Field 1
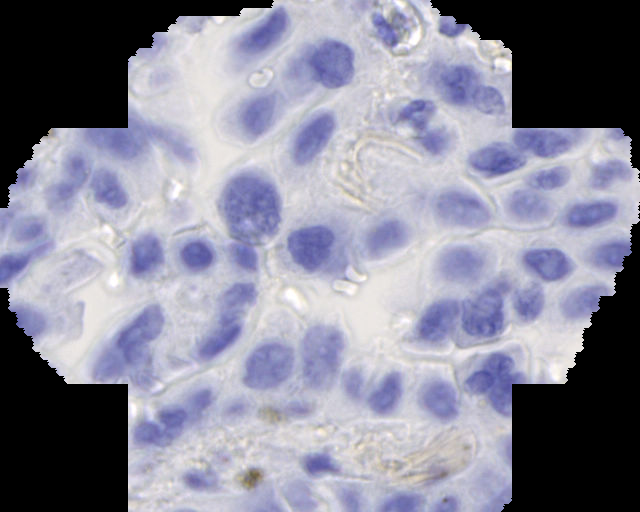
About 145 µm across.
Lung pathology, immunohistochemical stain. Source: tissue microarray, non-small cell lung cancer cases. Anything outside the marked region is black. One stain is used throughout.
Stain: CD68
Tissue: tumor
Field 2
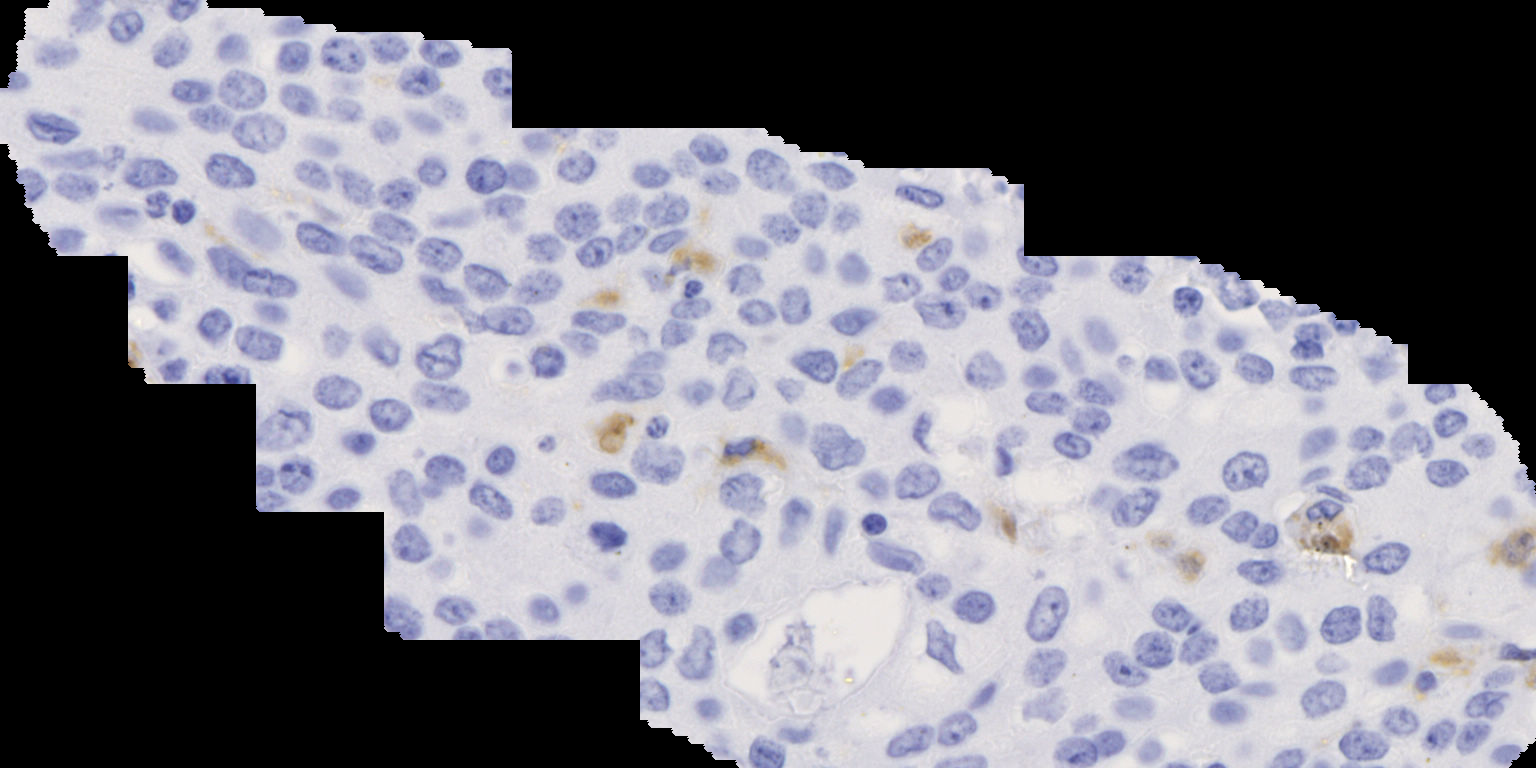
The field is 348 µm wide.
Tissue: tumor
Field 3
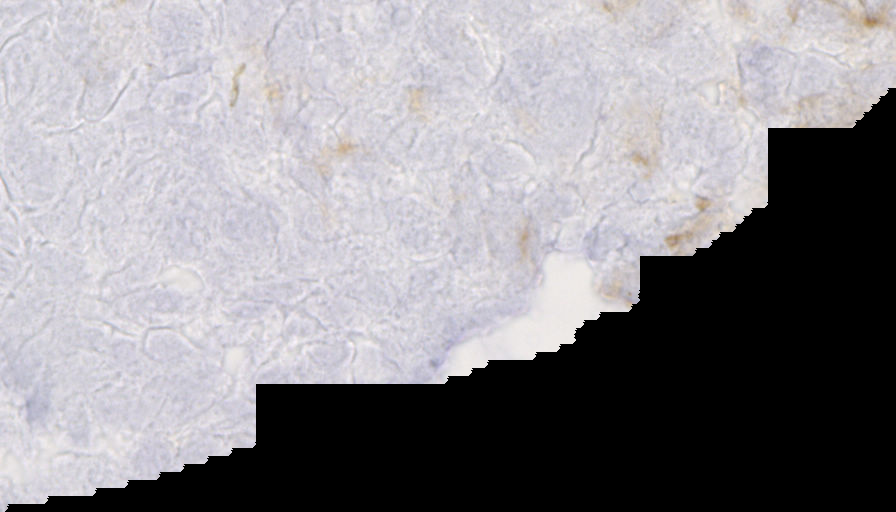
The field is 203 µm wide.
Tissue: necrosis
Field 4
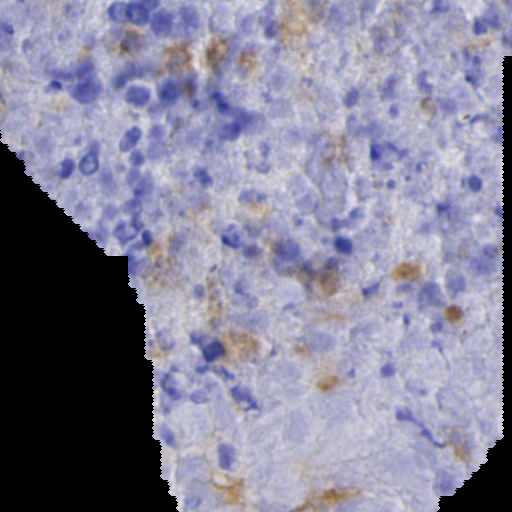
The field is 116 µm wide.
Tissue: necrosis